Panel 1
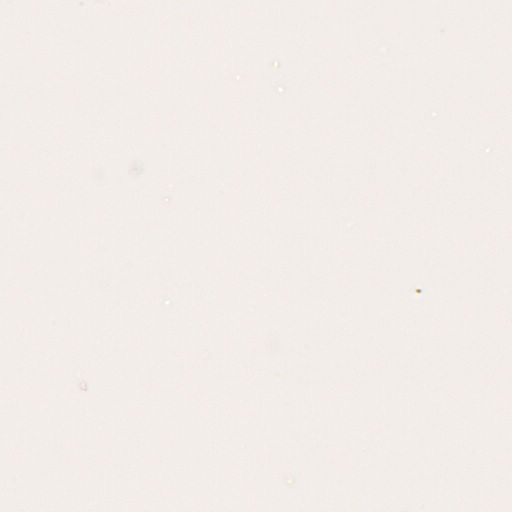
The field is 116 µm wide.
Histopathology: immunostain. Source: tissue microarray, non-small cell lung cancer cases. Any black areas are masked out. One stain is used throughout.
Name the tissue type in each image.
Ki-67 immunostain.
Background.
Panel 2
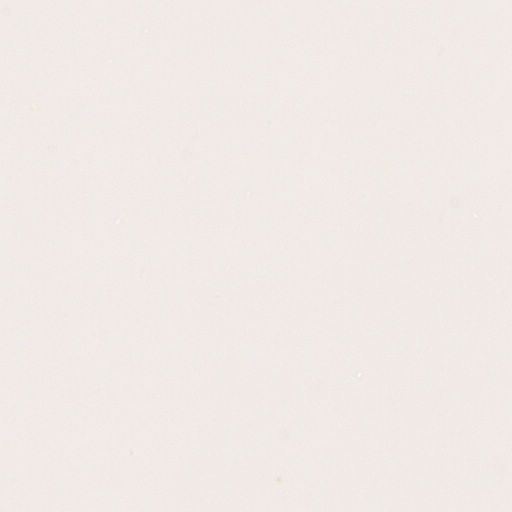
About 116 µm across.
Background.
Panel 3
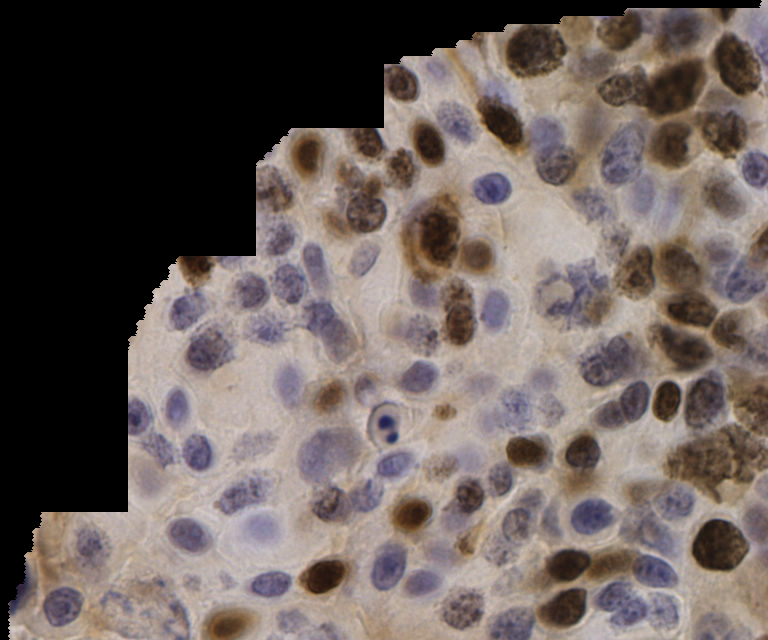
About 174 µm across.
Tumor cells.
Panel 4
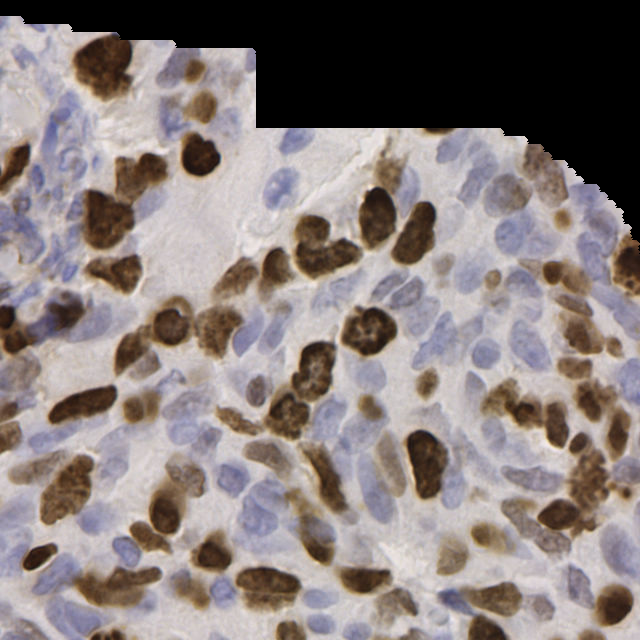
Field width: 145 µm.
Tumor cells.